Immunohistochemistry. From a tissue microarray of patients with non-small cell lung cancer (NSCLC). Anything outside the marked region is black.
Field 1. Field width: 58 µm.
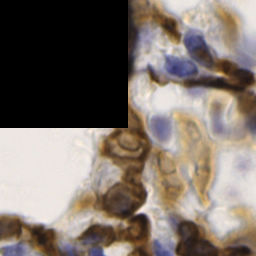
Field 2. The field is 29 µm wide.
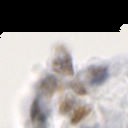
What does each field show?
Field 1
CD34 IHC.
Alveoli.
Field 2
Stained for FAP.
Alveoli.